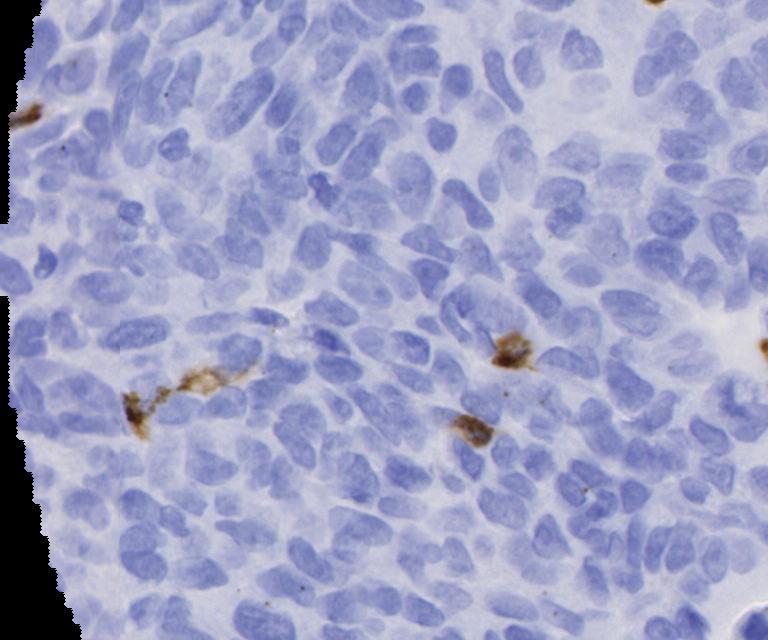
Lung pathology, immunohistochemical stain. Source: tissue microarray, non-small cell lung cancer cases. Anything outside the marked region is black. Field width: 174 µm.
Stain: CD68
Tissue: tumor